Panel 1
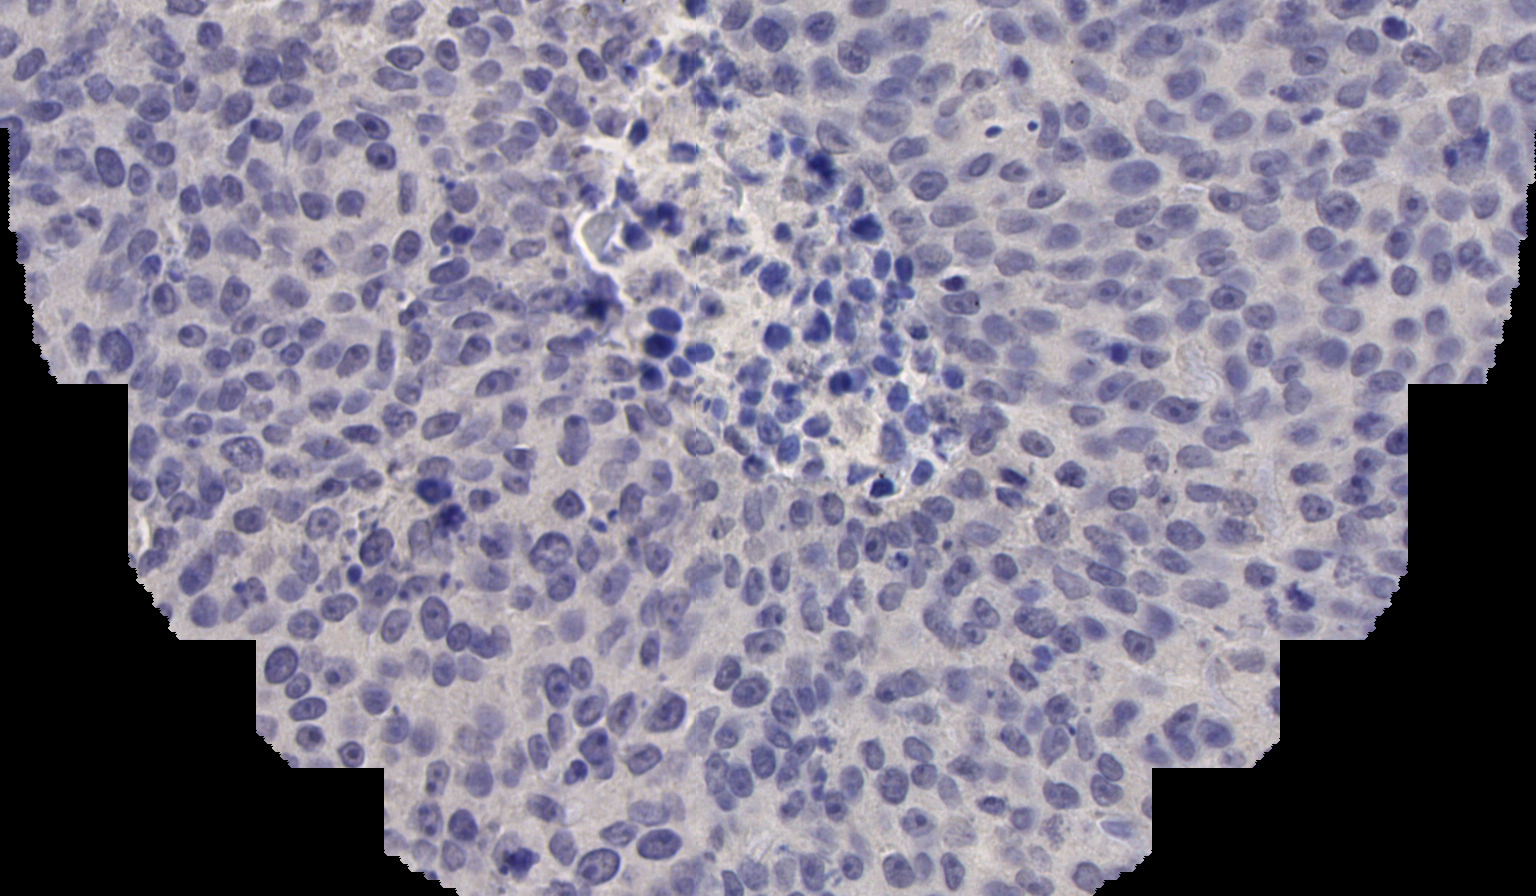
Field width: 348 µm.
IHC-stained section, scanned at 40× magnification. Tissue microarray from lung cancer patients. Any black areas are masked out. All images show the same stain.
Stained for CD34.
{"tissue": "tumor"}
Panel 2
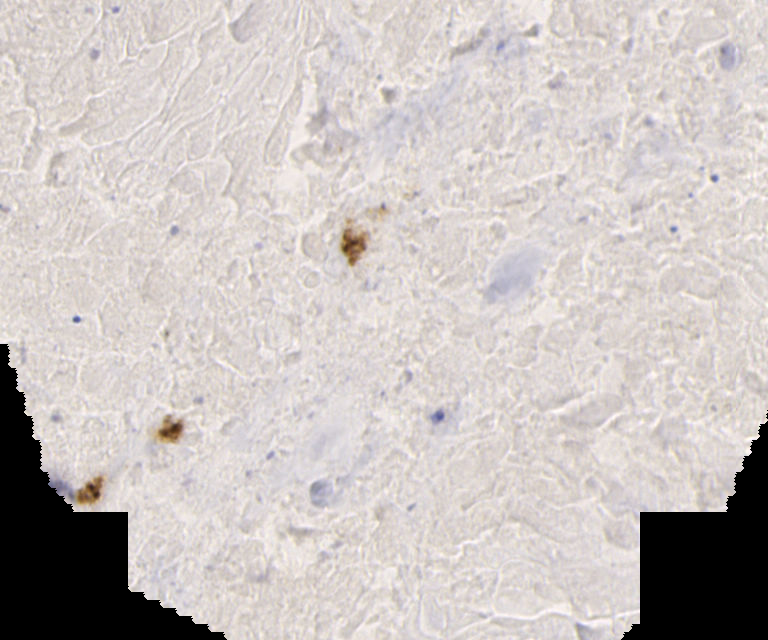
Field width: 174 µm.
{"tissue": "necrosis"}